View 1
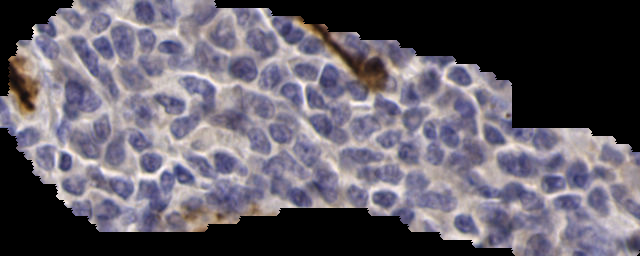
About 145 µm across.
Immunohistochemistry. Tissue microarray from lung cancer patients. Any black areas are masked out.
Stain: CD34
Tissue: immune cells
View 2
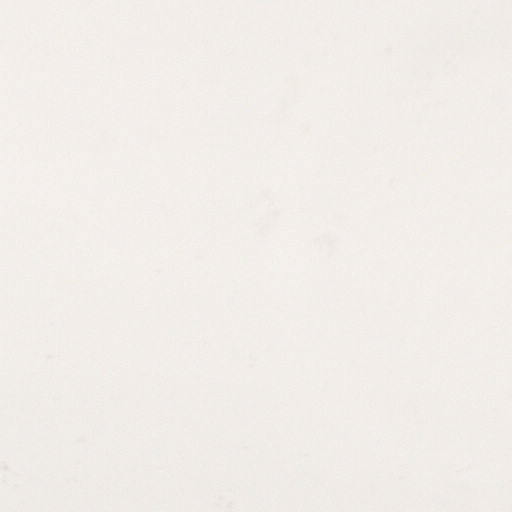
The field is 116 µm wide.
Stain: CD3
Tissue: background
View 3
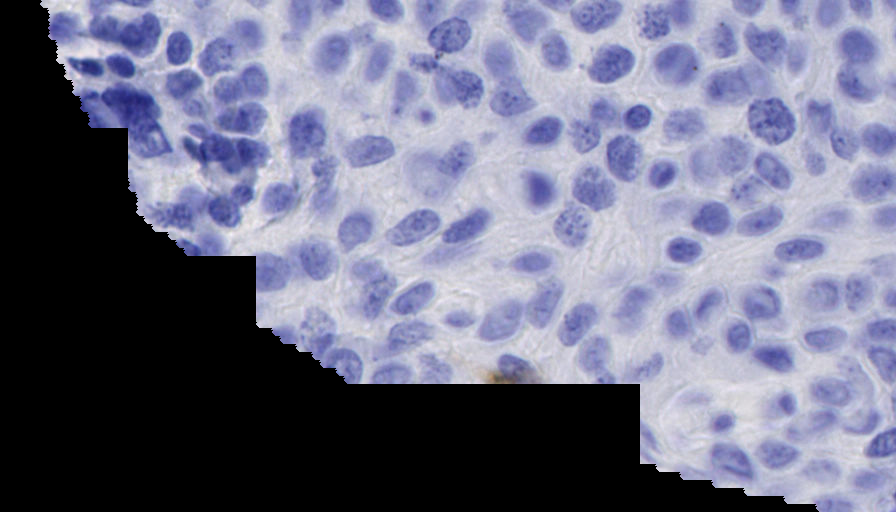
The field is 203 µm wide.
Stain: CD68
Tissue: tumor
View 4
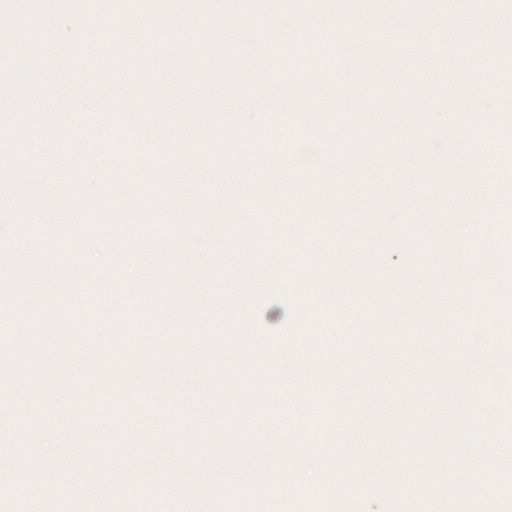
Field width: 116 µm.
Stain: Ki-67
Tissue: background
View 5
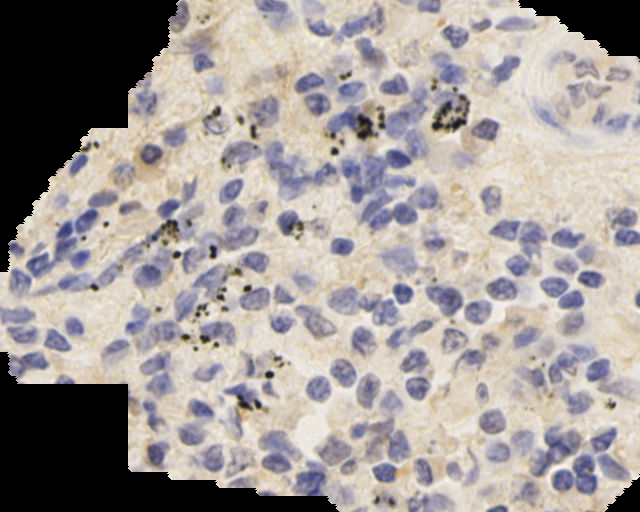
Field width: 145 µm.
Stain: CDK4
Tissue: stroma